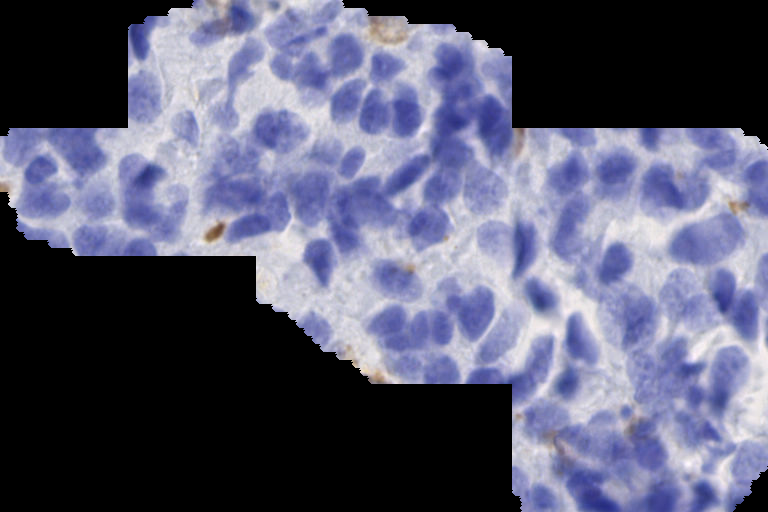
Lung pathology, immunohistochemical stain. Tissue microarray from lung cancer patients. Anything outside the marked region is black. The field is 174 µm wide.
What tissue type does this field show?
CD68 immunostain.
Tumor cells.